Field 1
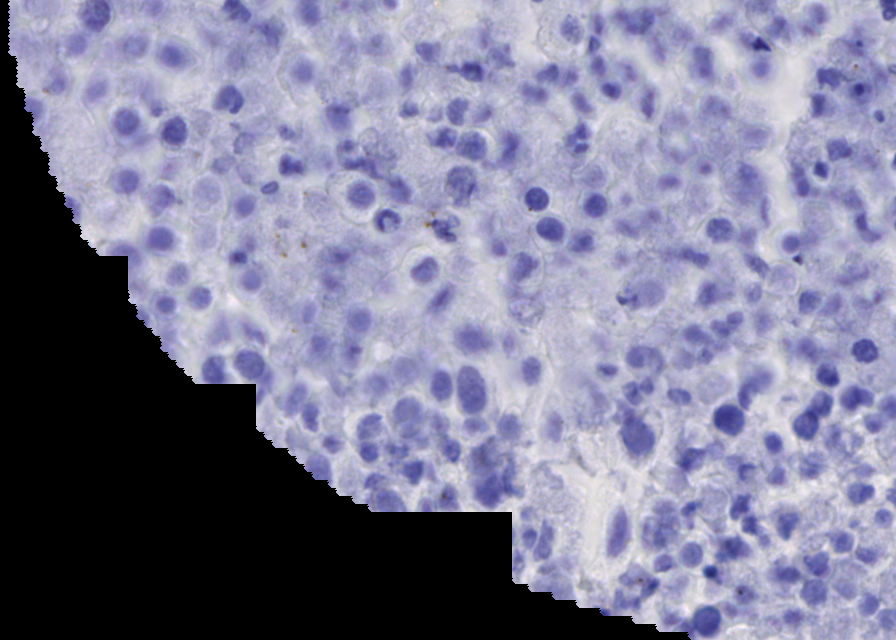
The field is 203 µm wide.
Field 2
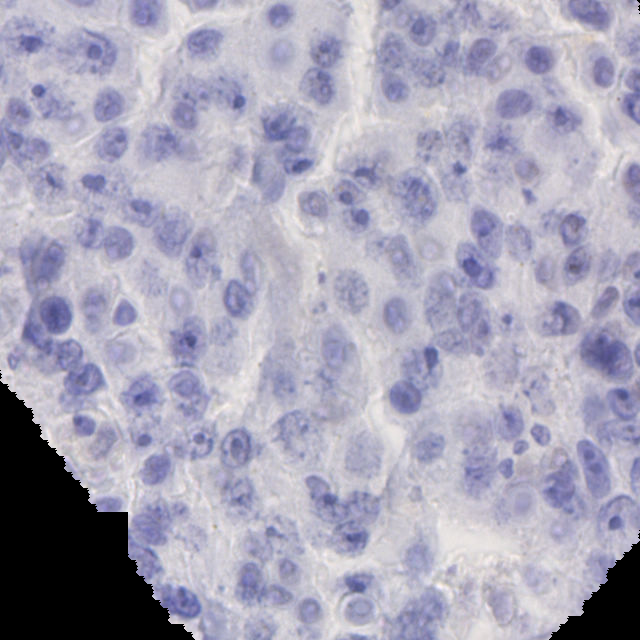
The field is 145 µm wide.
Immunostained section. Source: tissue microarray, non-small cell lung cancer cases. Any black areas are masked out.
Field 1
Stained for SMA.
Tumor.
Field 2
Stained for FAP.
The region was marked as tumor.